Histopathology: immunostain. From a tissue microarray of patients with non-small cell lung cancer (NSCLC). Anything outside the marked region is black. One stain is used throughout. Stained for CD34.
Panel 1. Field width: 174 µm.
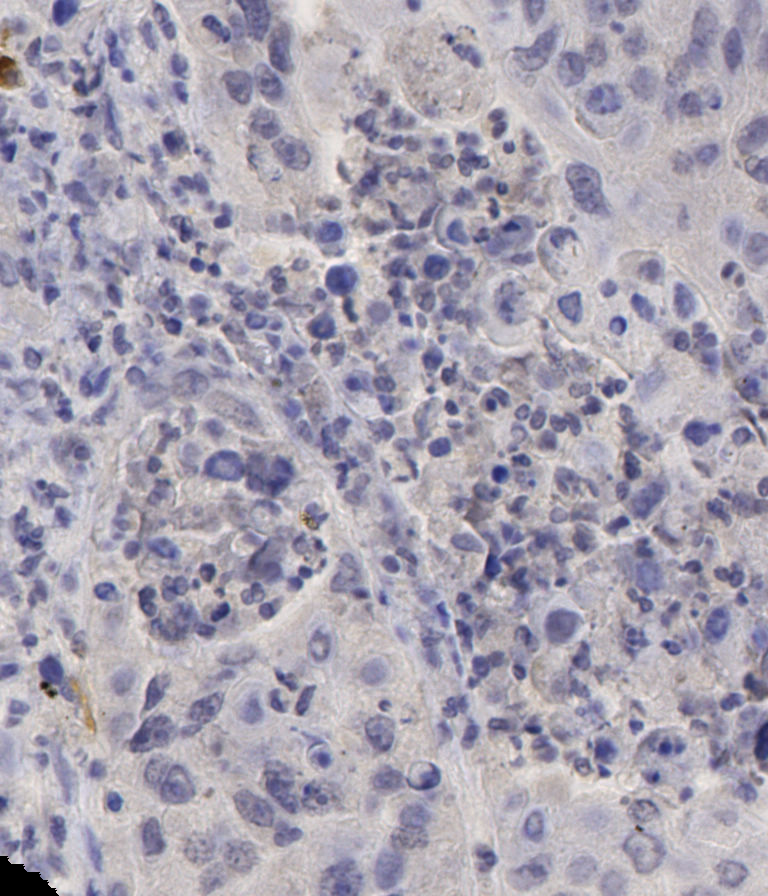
The field consists mainly of tumor cells.
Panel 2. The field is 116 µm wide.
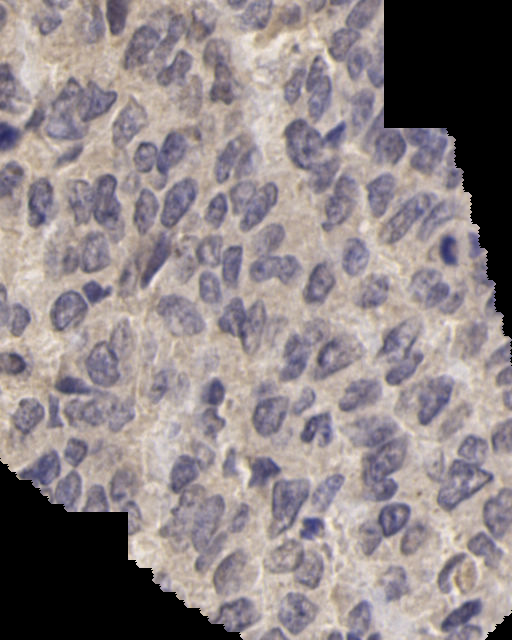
Tissue type: tumor cells.
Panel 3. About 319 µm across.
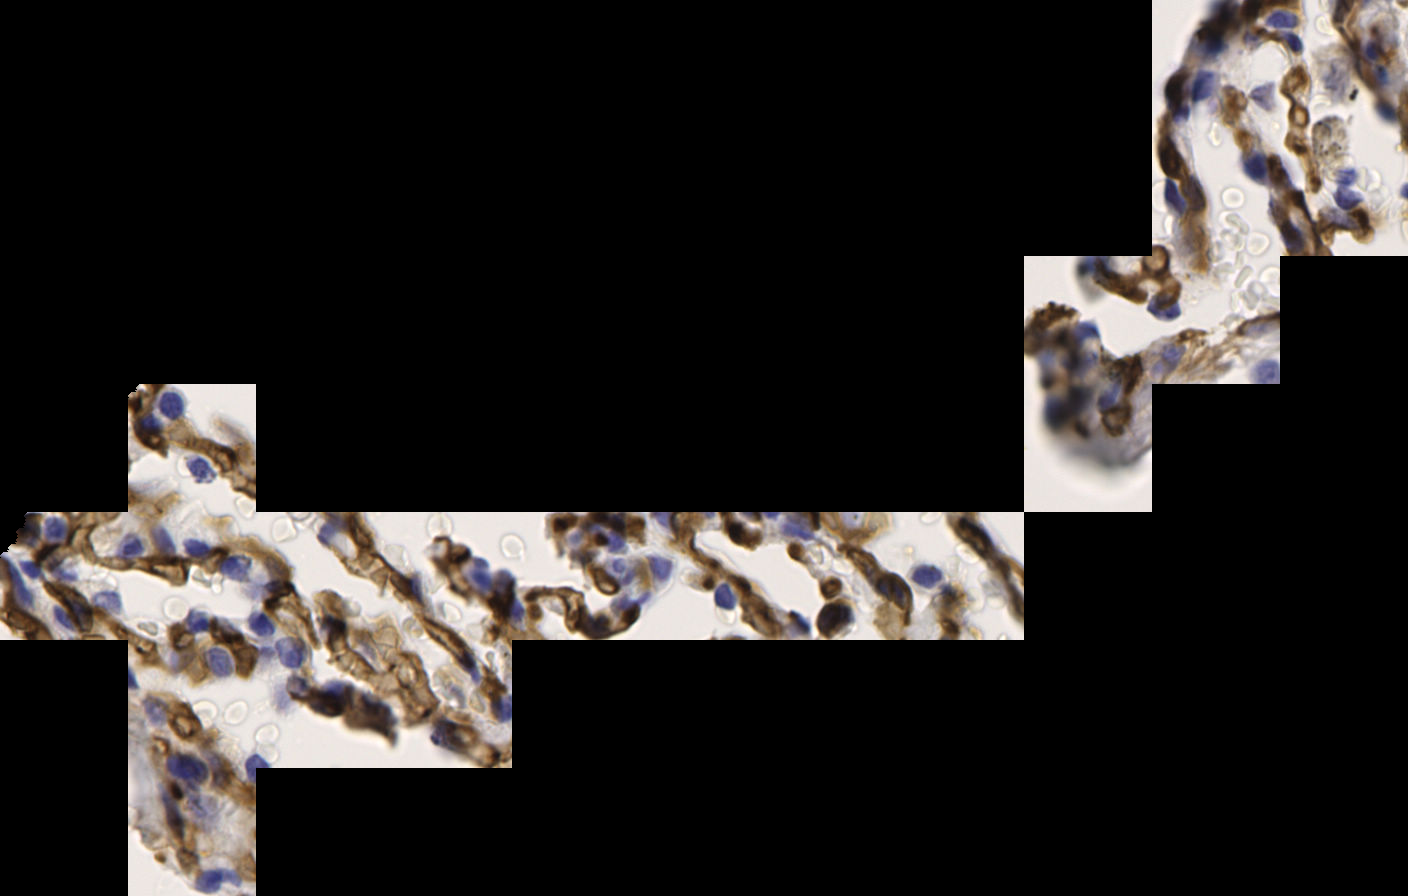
The field consists mainly of alveolar tissue.
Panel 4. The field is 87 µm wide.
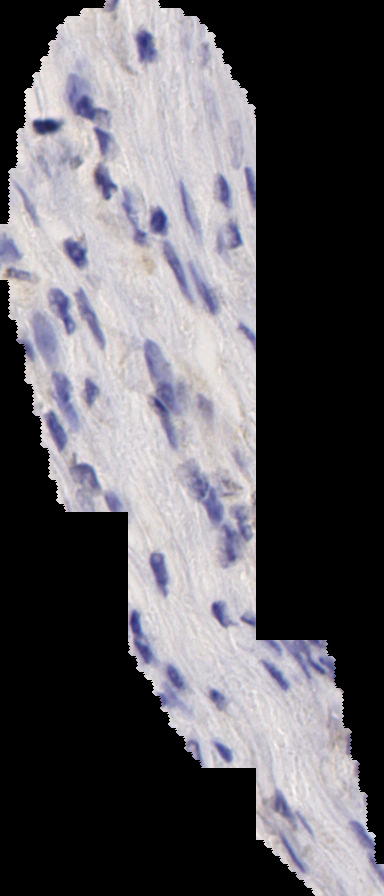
Predominantly stromal tissue.